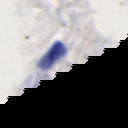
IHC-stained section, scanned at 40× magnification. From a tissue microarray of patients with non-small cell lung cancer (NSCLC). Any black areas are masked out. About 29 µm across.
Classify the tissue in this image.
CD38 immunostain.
Alveolar tissue.